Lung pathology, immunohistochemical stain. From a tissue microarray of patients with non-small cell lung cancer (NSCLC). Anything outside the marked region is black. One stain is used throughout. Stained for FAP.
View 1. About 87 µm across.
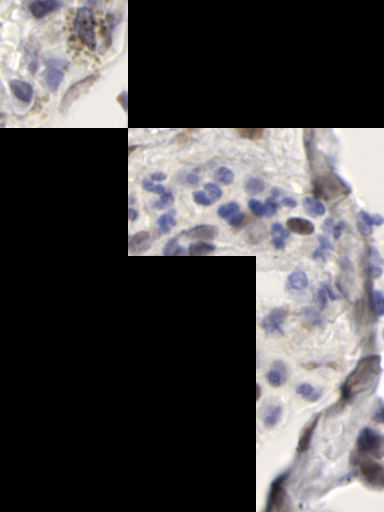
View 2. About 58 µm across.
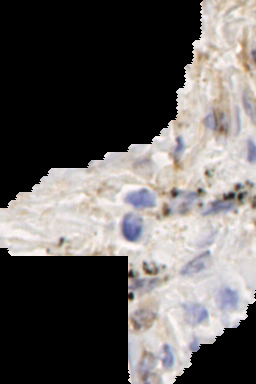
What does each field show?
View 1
Alveolar tissue.
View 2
Stromal tissue.